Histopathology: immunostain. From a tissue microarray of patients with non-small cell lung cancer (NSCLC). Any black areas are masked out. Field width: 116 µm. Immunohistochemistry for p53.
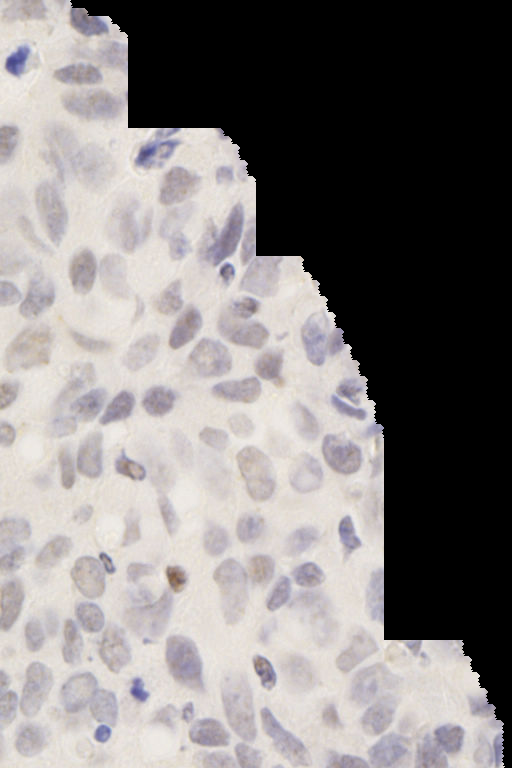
The region was marked as tumor cells.